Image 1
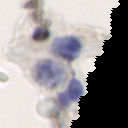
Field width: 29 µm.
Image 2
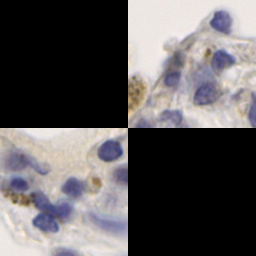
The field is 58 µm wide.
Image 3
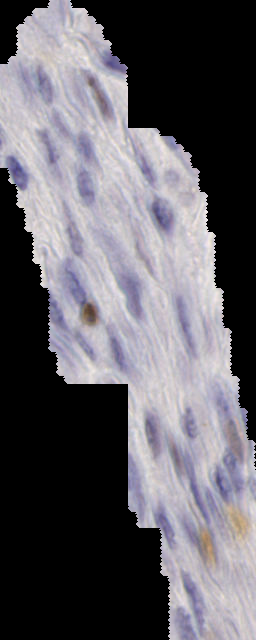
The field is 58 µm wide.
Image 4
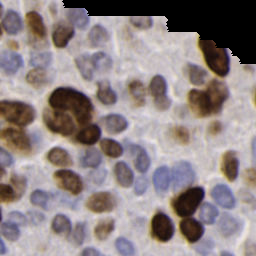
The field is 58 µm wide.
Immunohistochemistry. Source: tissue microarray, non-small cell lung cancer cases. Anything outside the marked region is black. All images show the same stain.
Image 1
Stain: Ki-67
Tissue: alveoli
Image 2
Tissue: alveoli
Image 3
Tissue: stroma
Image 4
Tissue: tumor